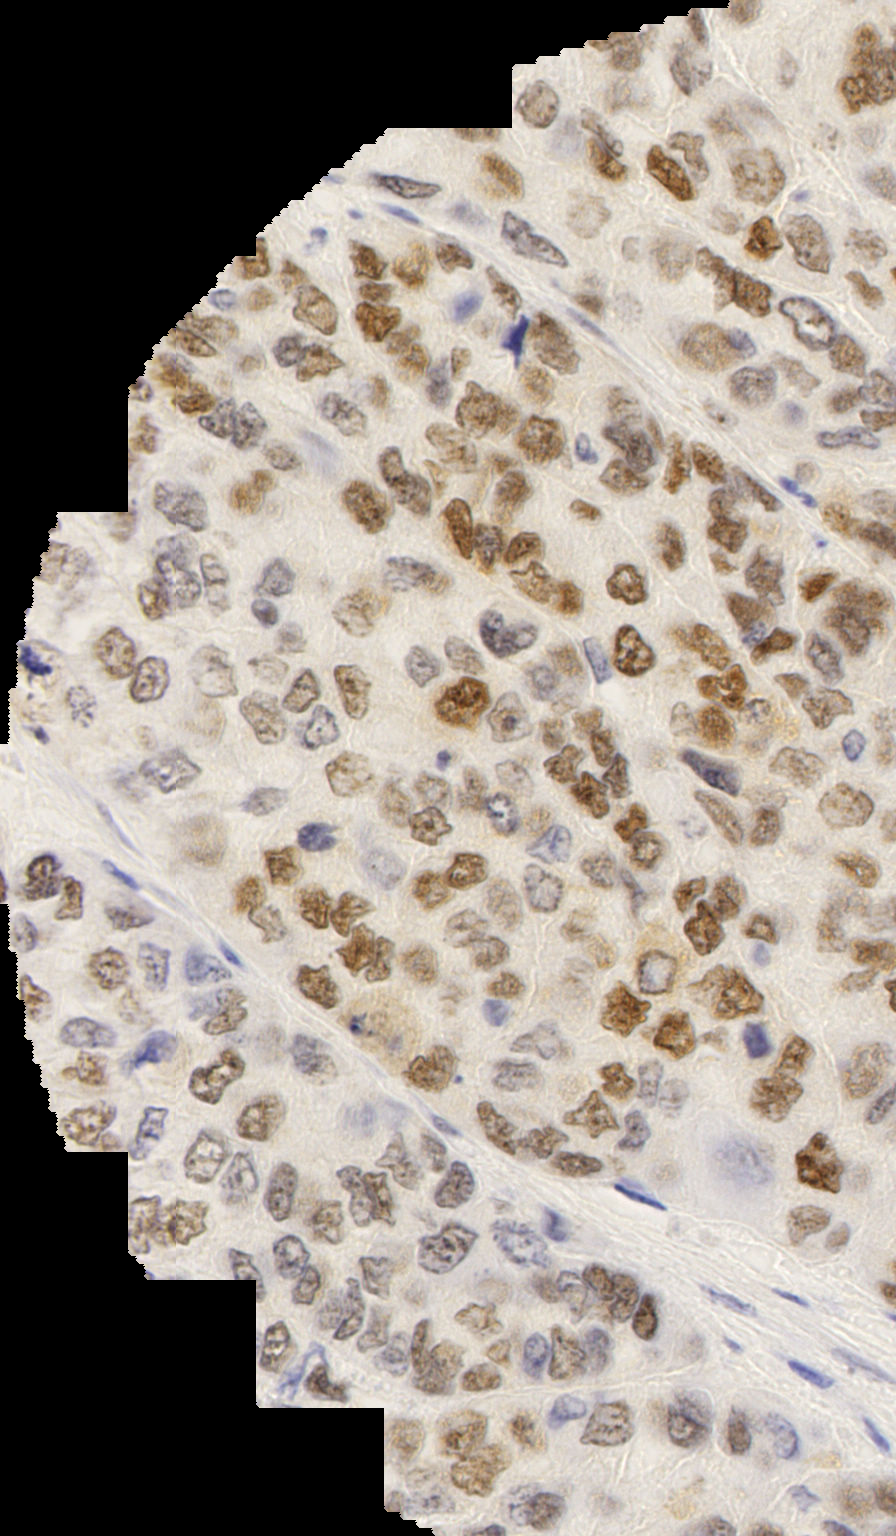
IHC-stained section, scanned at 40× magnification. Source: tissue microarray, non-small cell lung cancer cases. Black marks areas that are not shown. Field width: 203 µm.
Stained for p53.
The field consists mainly of tumor cells.